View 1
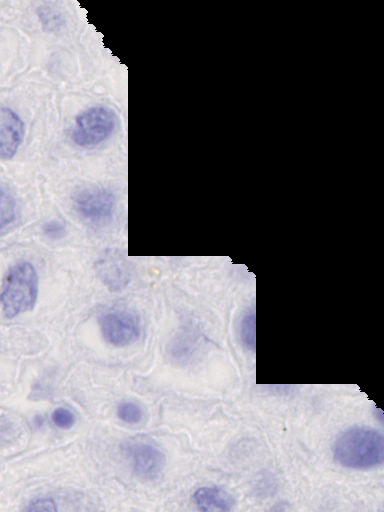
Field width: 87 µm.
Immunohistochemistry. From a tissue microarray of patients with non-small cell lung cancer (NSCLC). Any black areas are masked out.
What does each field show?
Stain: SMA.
Tumor tissue.
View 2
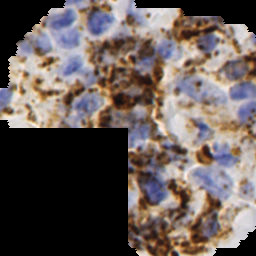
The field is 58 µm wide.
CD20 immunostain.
Immune cells.